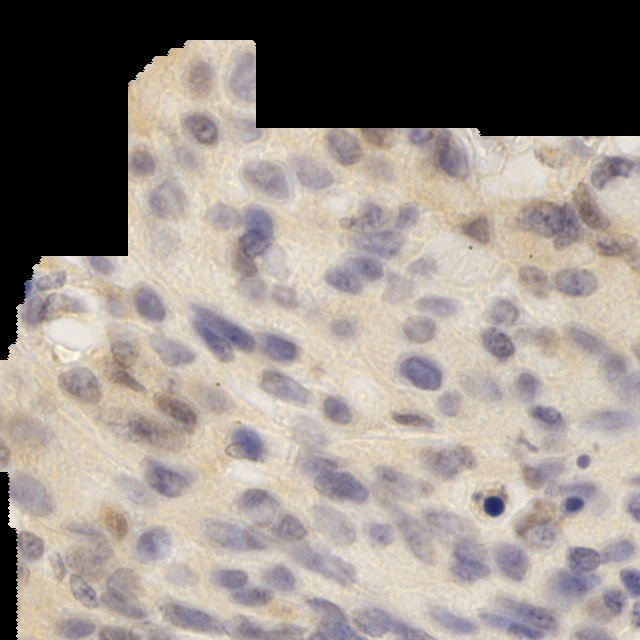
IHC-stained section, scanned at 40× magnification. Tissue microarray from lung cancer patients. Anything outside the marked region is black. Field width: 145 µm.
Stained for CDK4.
The field consists mainly of tumor.